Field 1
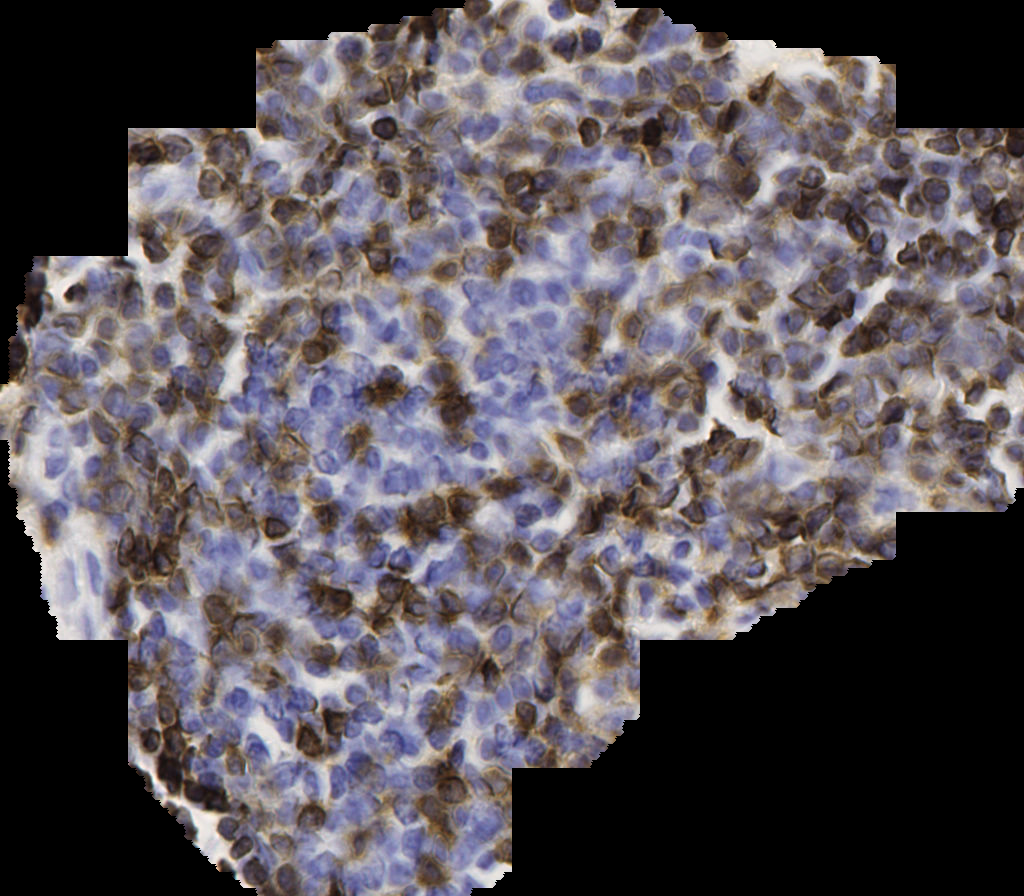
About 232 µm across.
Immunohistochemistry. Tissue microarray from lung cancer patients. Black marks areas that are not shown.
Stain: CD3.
Predominantly immune cells.
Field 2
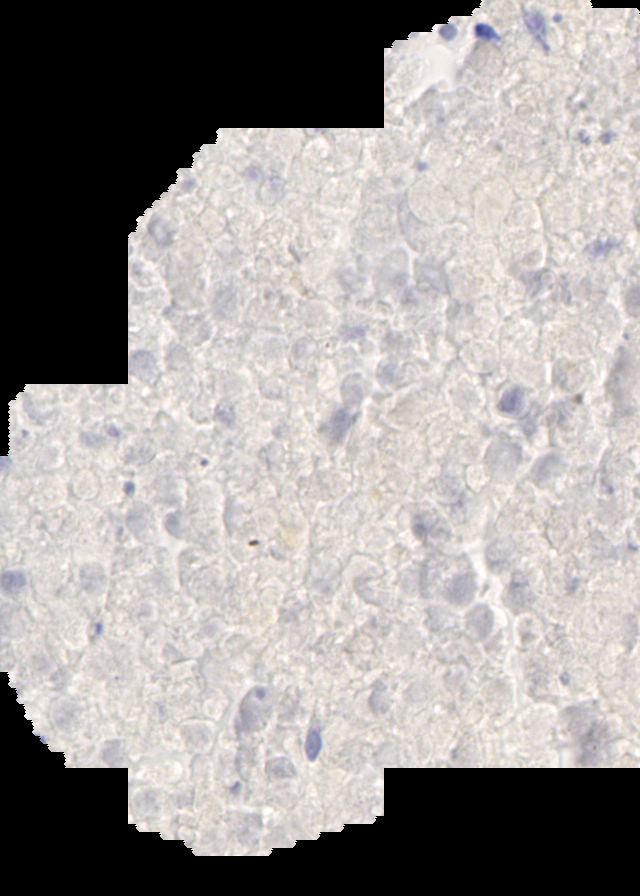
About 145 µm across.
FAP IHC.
Tissue type: necrosis.
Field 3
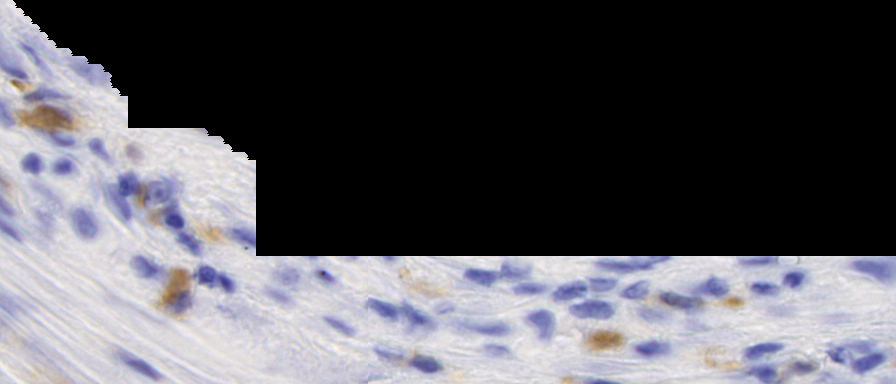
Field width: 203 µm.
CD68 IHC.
The region was marked as stroma.
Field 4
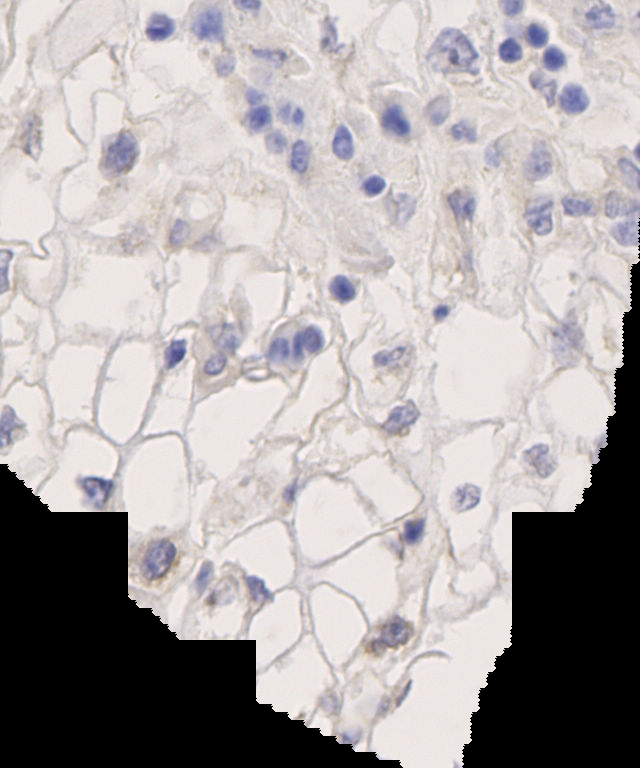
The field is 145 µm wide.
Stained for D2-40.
Predominantly tumor.